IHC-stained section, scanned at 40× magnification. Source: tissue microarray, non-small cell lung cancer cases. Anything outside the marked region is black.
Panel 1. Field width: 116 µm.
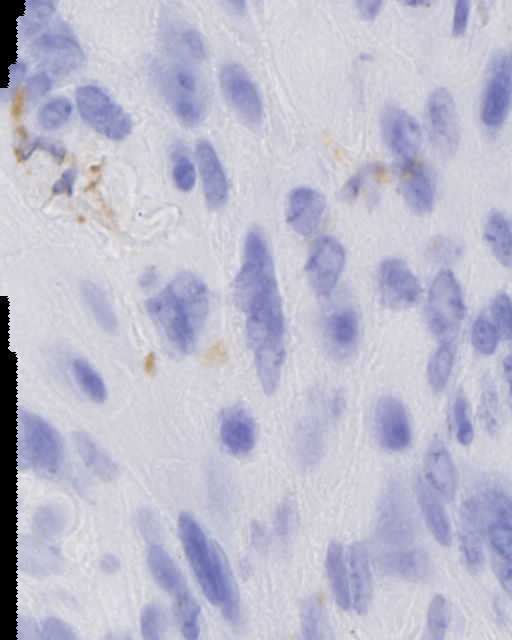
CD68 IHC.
Tissue type: tumor.
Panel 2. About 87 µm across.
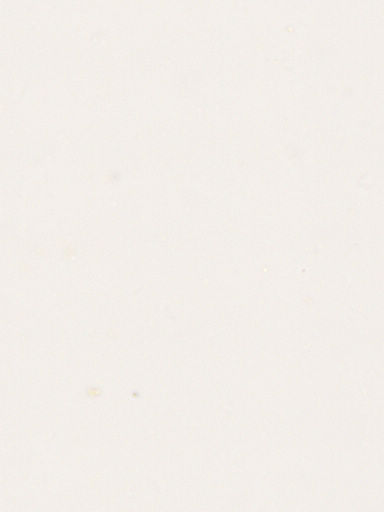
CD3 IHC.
Labeled "background".
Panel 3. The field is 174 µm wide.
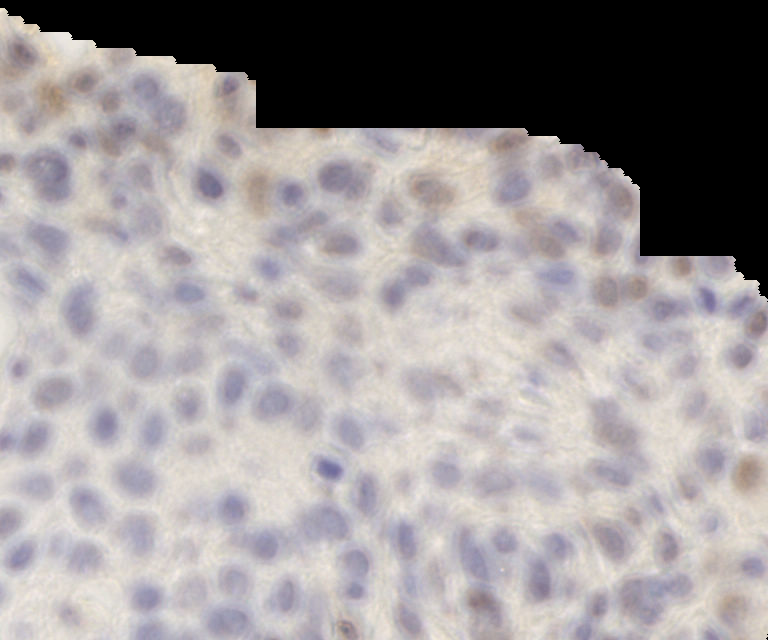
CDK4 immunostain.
Tissue type: tumor.
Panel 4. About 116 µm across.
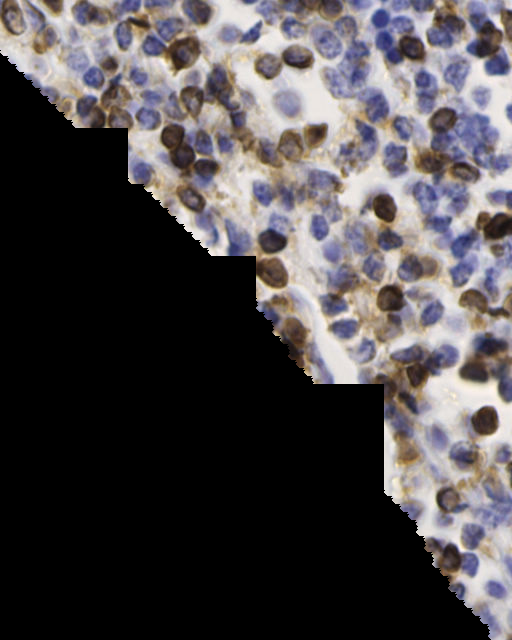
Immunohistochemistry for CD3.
Predominantly immune cells.